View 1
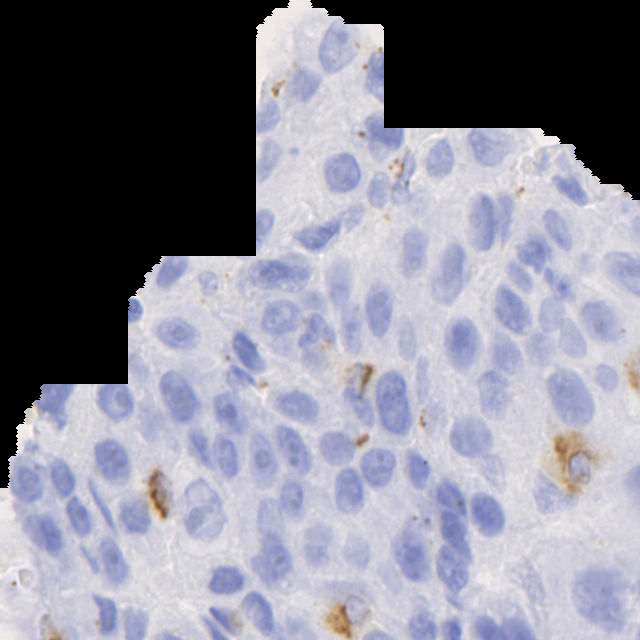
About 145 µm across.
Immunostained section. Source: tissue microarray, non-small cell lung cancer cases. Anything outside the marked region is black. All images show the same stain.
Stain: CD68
Tissue: tumor
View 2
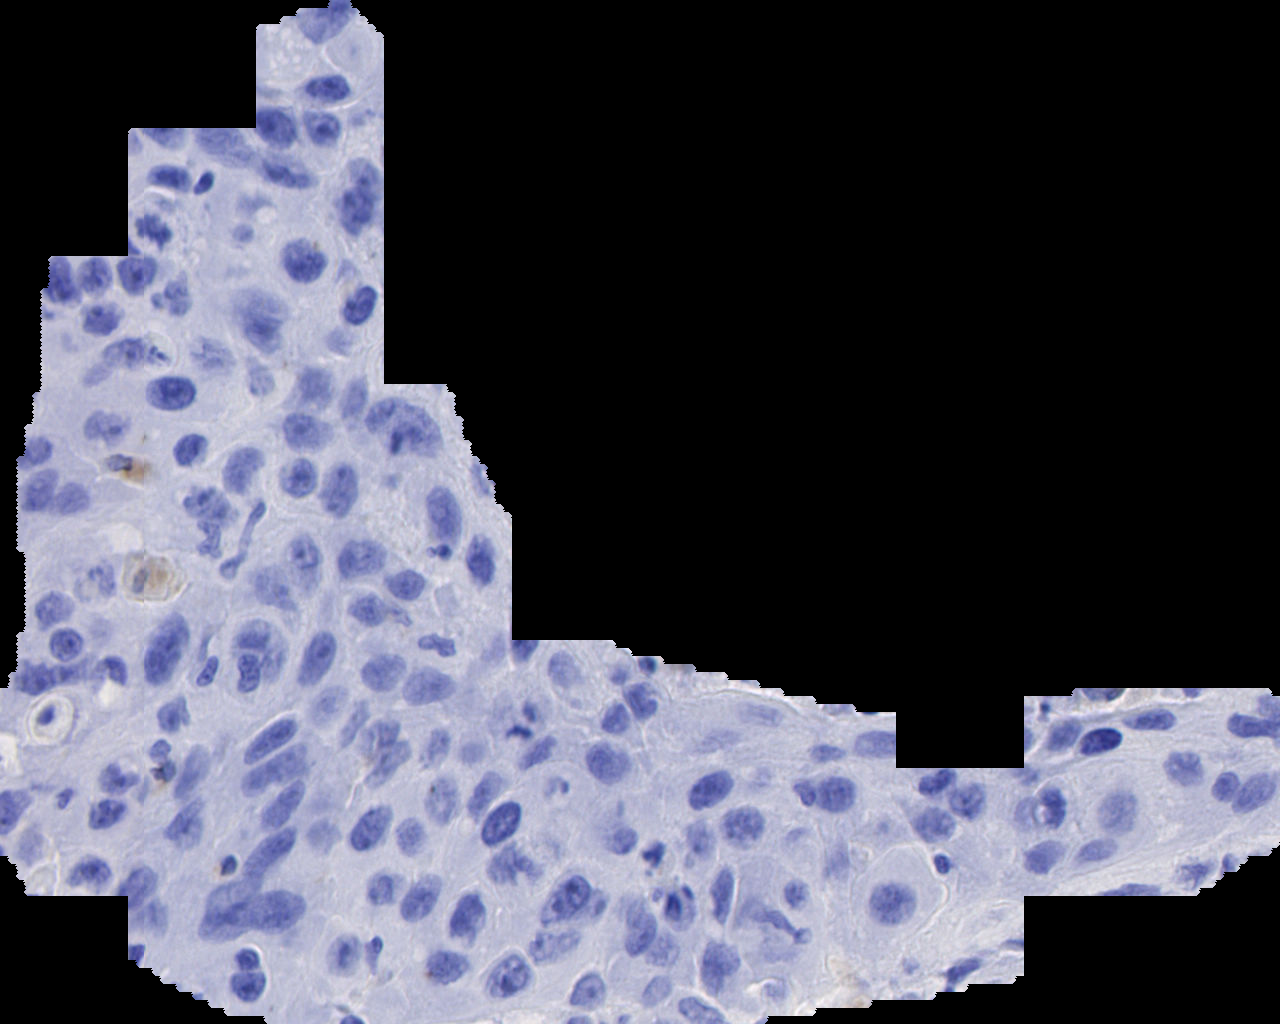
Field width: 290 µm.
Tissue: tumor